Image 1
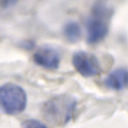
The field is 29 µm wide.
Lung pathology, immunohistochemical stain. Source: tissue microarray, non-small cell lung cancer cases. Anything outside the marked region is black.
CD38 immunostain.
The field consists mainly of alveolar tissue.
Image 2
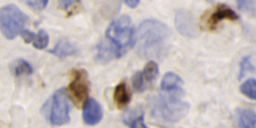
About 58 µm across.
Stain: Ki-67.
Tissue type: alveolar tissue.
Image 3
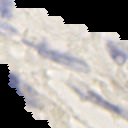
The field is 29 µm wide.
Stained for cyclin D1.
This field shows stroma.